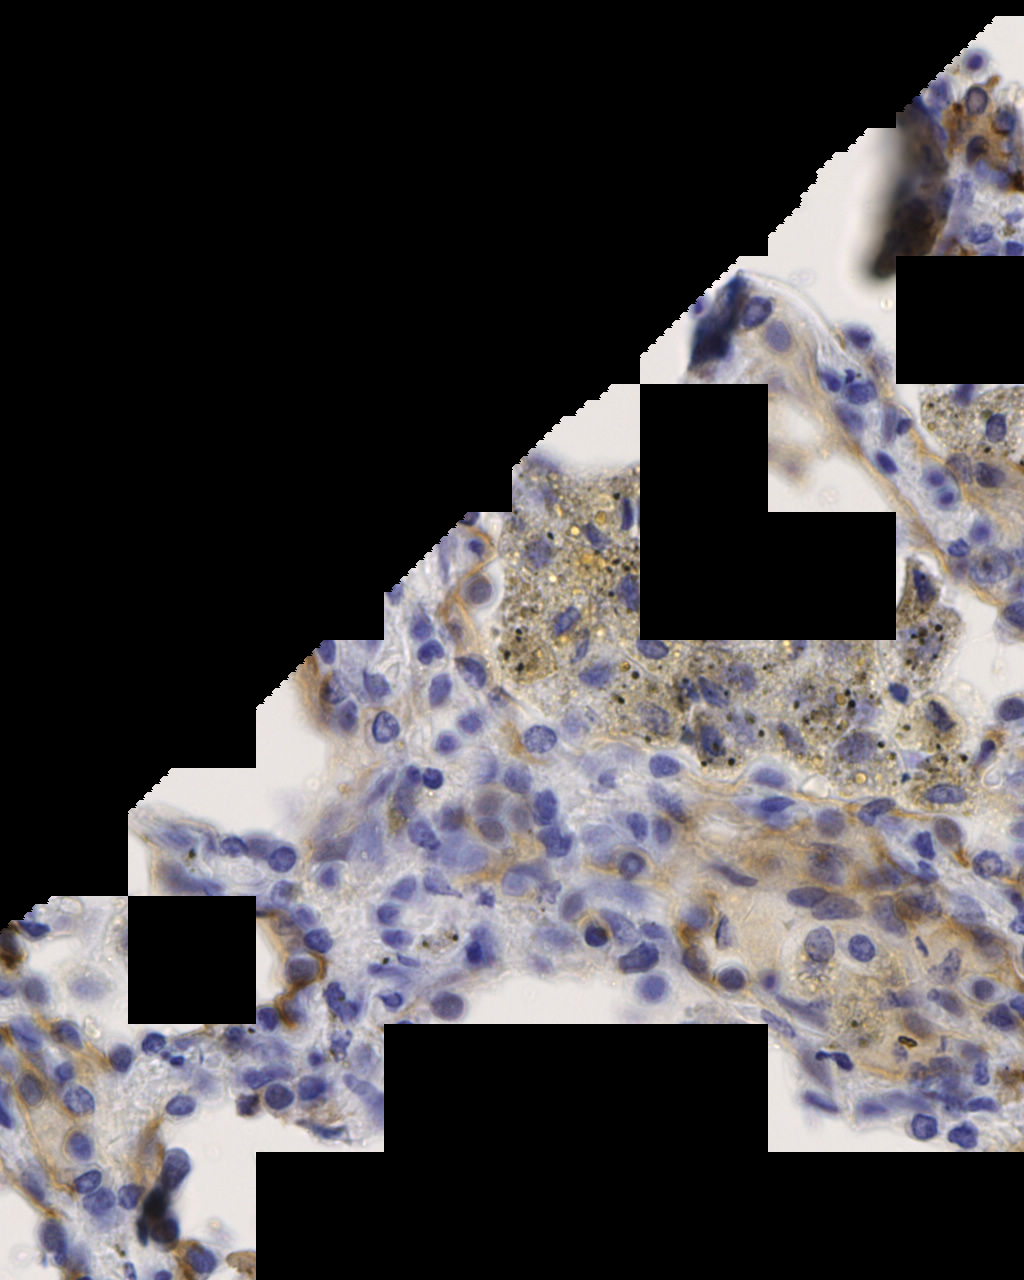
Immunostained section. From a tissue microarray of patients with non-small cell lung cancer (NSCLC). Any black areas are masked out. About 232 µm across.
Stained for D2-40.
Alveolar tissue.